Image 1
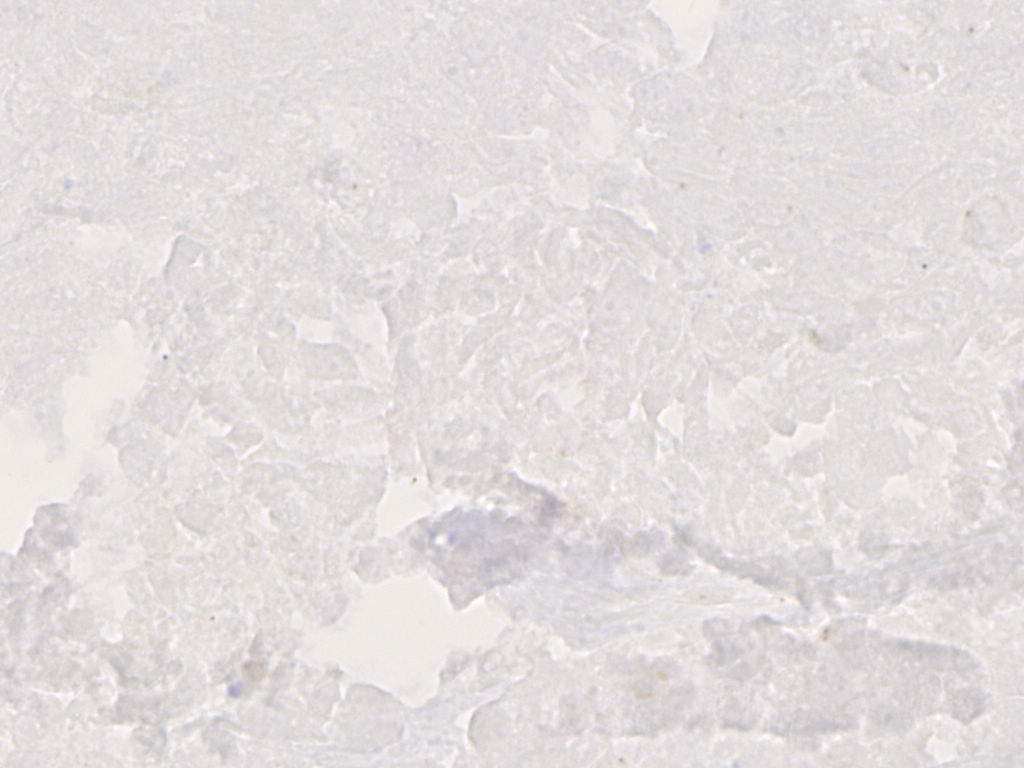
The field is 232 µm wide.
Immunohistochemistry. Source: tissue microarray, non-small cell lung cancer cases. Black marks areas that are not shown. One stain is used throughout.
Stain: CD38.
Necrosis.
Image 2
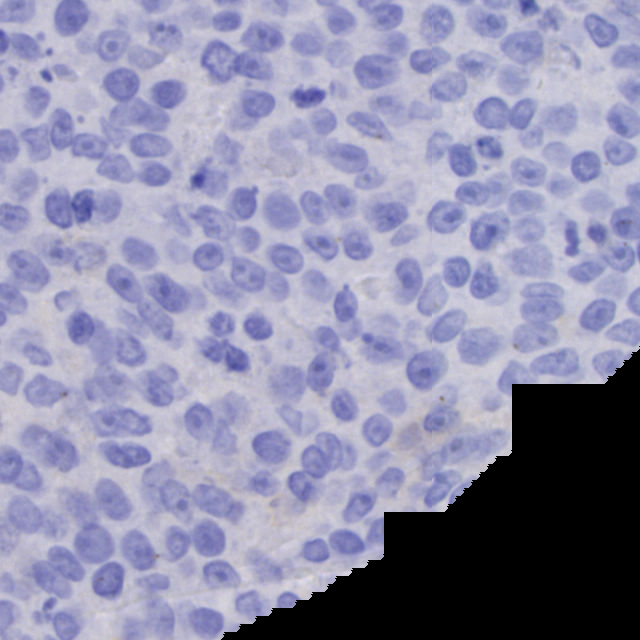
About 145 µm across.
The region was marked as tumor tissue.
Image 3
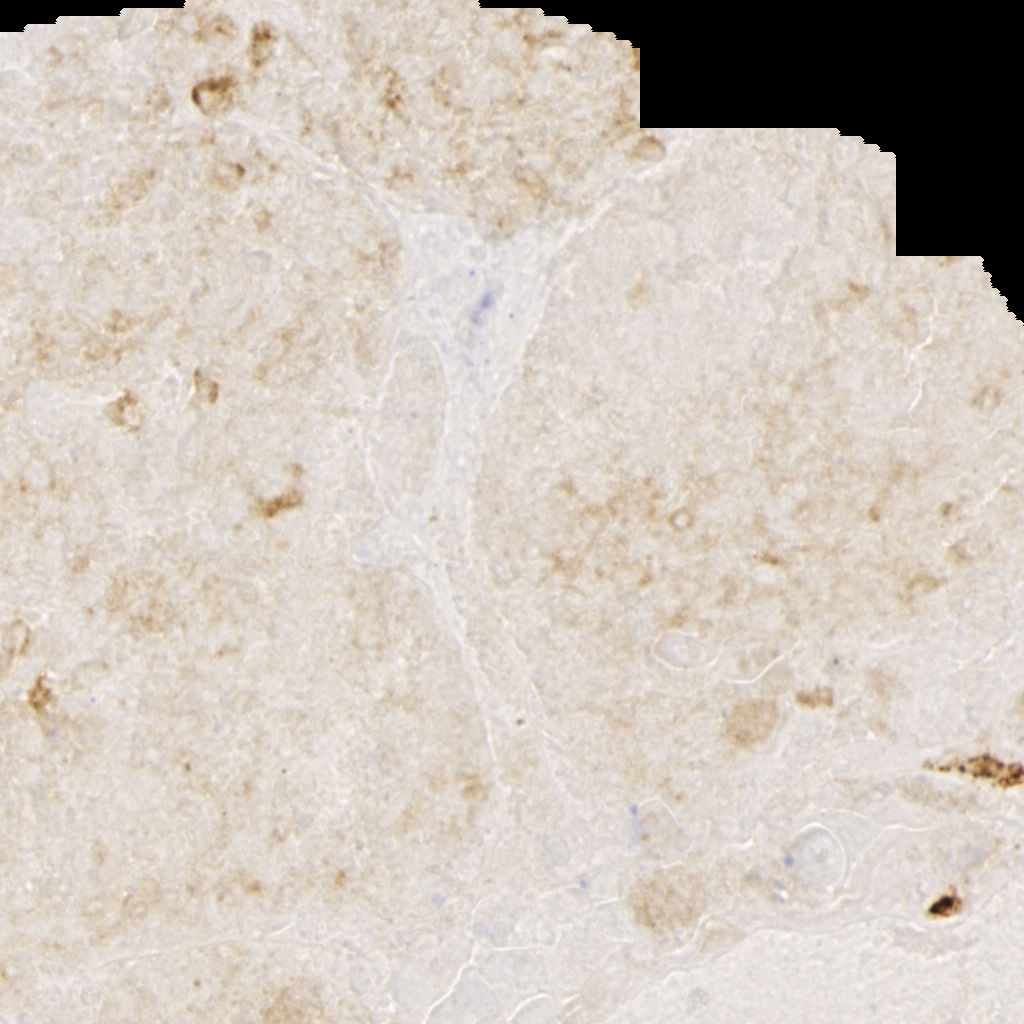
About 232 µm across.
Tissue type: necrosis.